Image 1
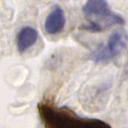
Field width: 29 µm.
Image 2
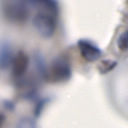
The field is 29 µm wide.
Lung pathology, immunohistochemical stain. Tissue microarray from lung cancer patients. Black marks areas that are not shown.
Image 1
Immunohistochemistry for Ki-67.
The region was marked as alveoli.
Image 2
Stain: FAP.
Tissue type: alveoli.